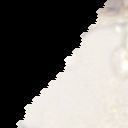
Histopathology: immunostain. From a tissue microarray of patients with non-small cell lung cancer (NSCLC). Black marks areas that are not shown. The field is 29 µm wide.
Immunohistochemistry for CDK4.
{"tissue": "alveoli"}